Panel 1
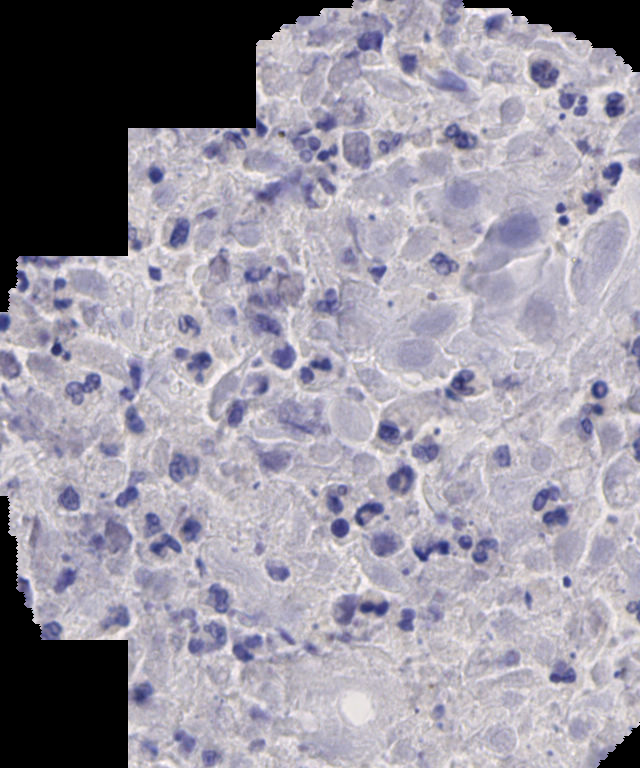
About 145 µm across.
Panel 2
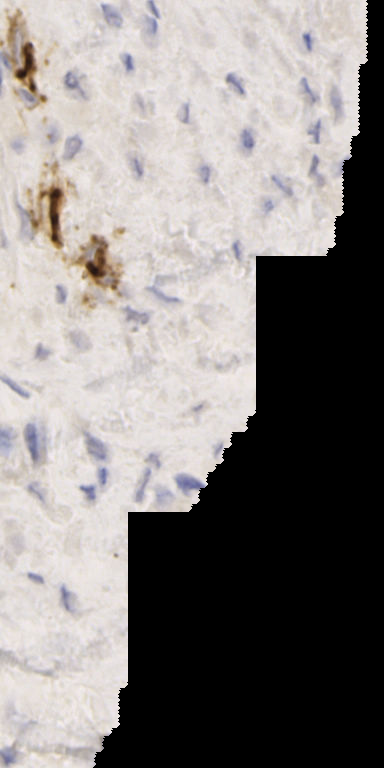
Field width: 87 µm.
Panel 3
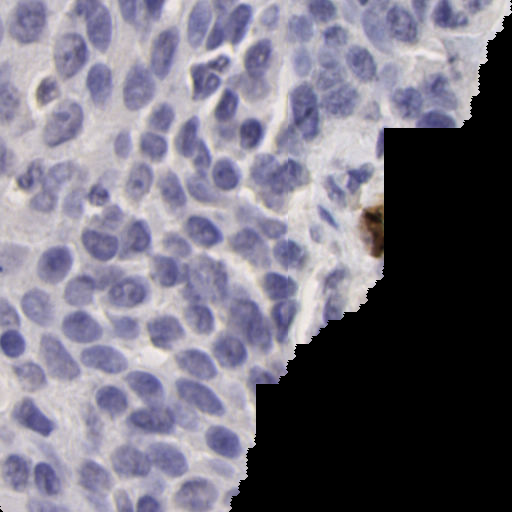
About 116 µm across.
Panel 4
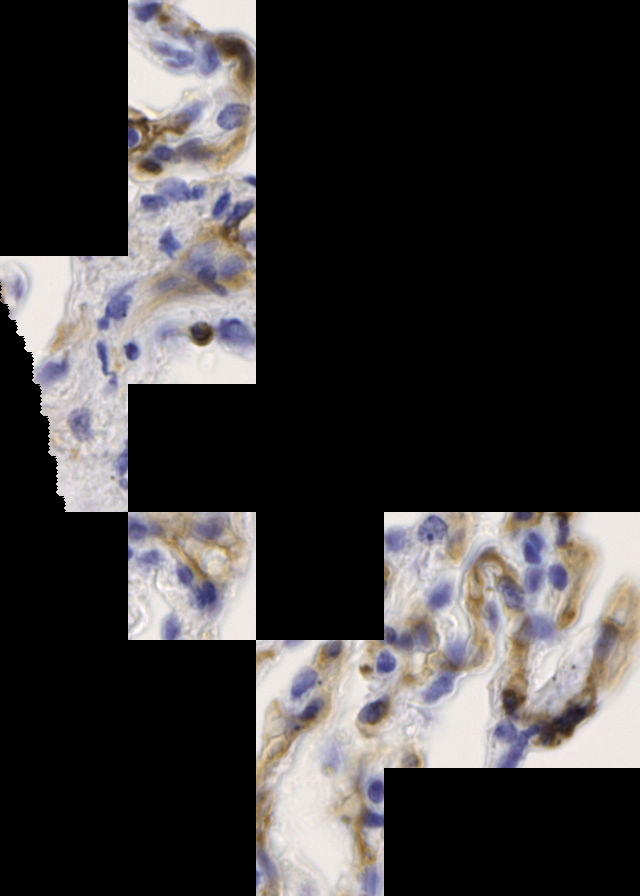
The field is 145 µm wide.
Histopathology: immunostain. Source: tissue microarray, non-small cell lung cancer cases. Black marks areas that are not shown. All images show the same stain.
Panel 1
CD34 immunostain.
{"tissue": "necrosis"}
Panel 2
{"tissue": "stroma"}
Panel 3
{"tissue": "tumor"}
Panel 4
{"tissue": "alveoli"}